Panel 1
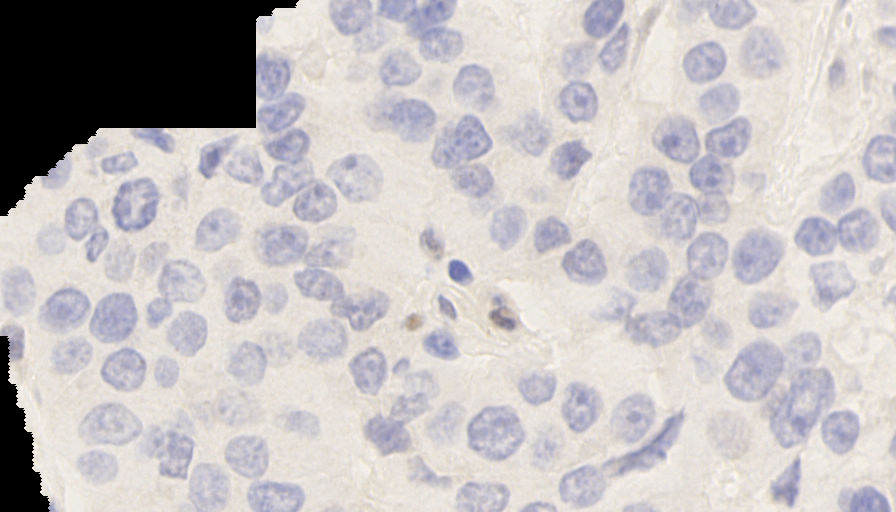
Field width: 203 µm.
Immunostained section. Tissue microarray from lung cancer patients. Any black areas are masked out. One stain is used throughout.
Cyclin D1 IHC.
The field consists mainly of tumor tissue.
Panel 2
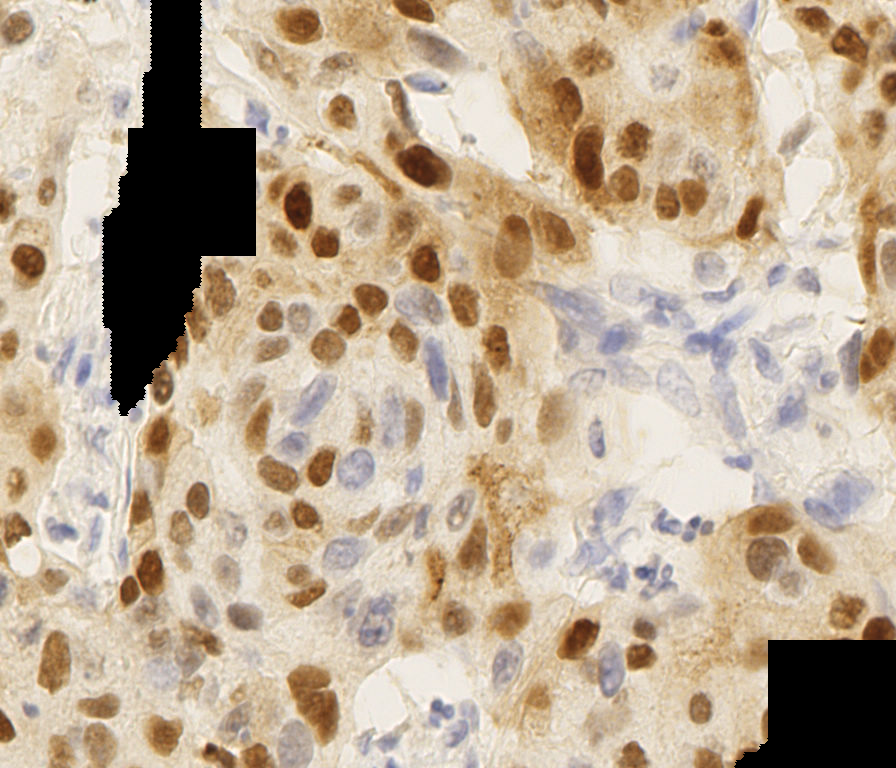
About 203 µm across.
The field consists mainly of tumor tissue.
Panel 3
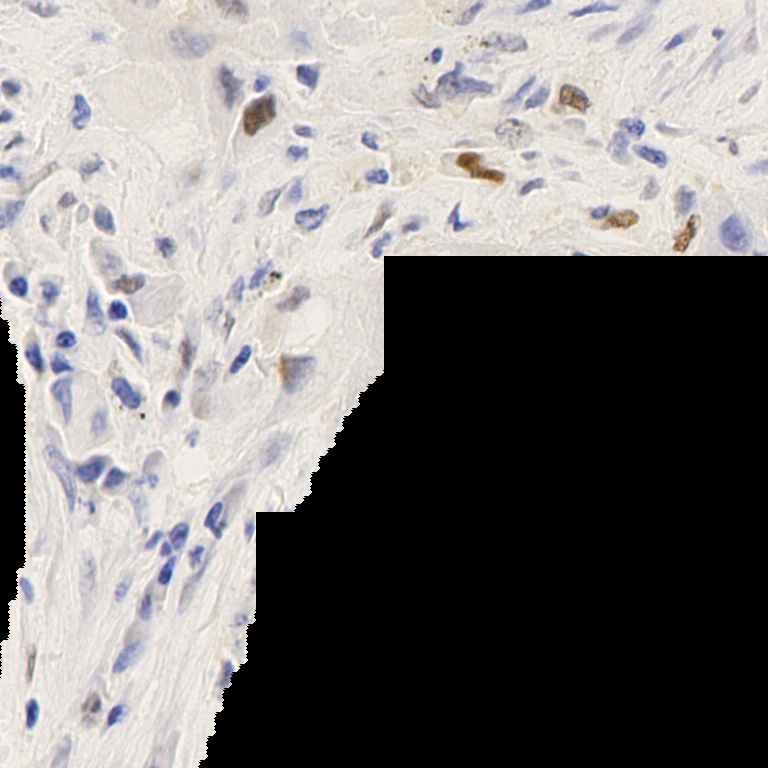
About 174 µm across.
Stromal tissue.